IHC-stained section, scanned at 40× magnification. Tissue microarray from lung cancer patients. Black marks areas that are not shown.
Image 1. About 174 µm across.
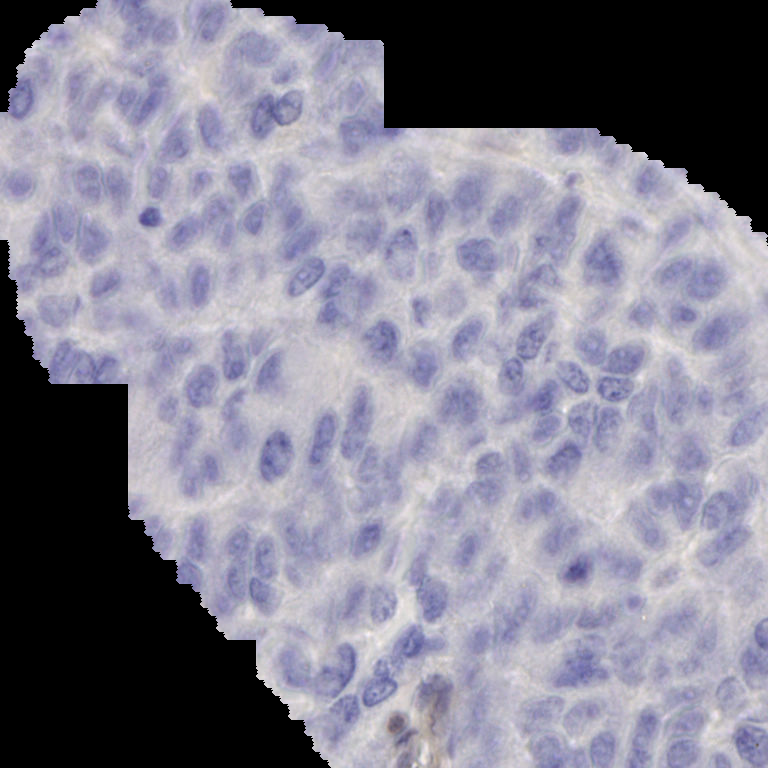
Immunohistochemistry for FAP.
{"tissue": "tumor"}
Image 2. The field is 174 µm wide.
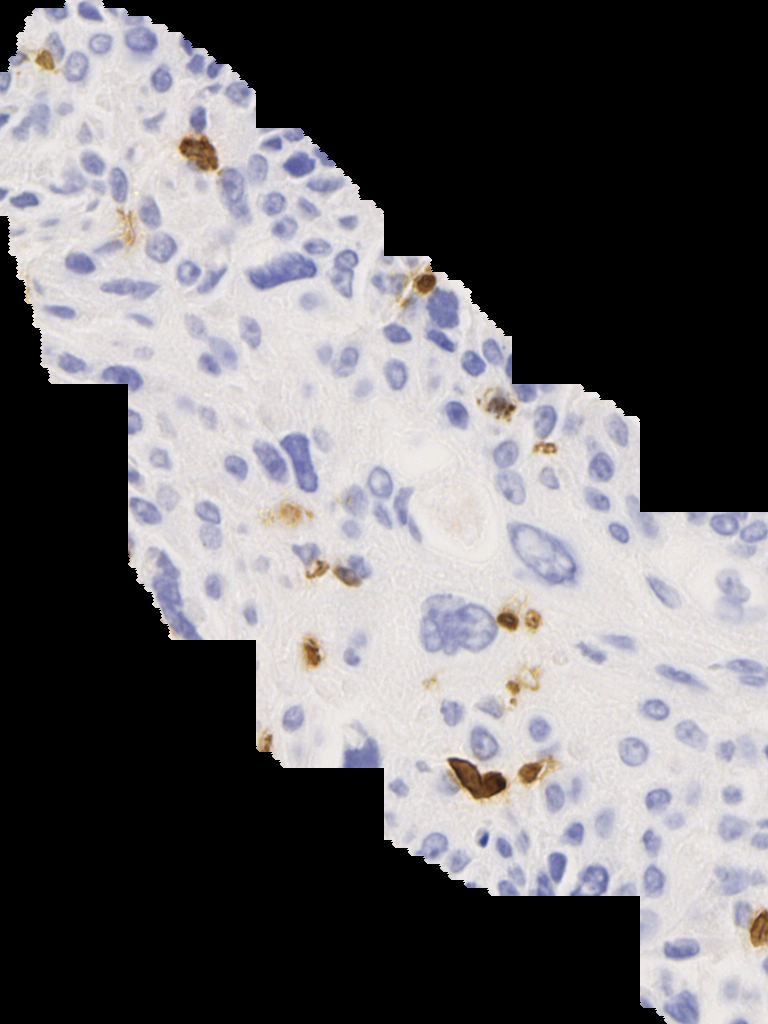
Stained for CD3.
{"tissue": "tumor"}
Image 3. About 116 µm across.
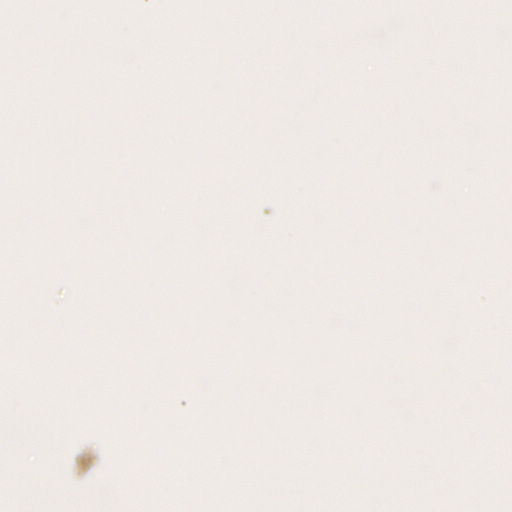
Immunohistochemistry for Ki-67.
{"tissue": "background"}
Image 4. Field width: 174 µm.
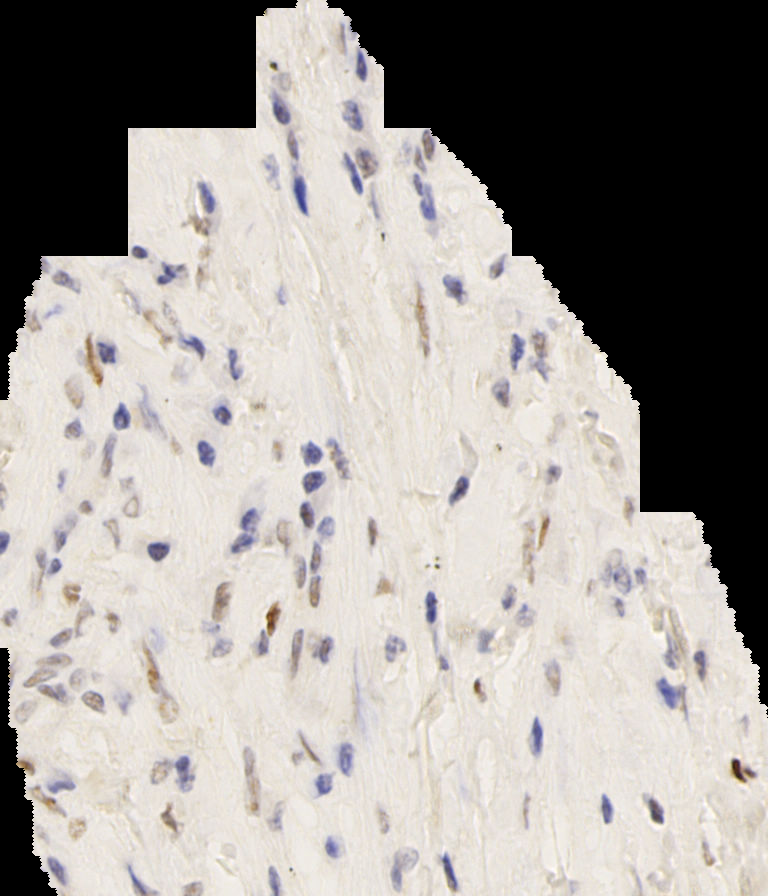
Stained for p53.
{"tissue": "stroma"}
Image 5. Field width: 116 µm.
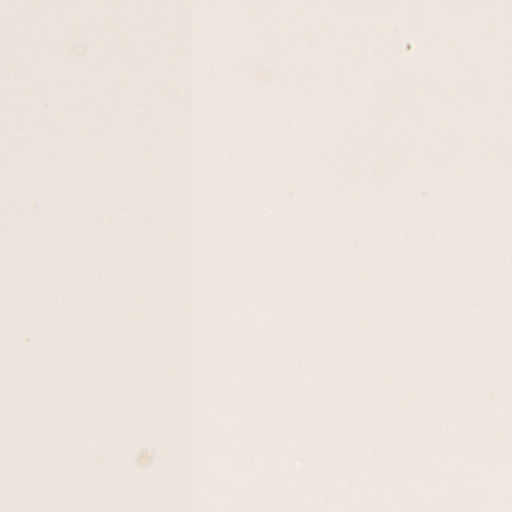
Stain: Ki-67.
{"tissue": "background"}